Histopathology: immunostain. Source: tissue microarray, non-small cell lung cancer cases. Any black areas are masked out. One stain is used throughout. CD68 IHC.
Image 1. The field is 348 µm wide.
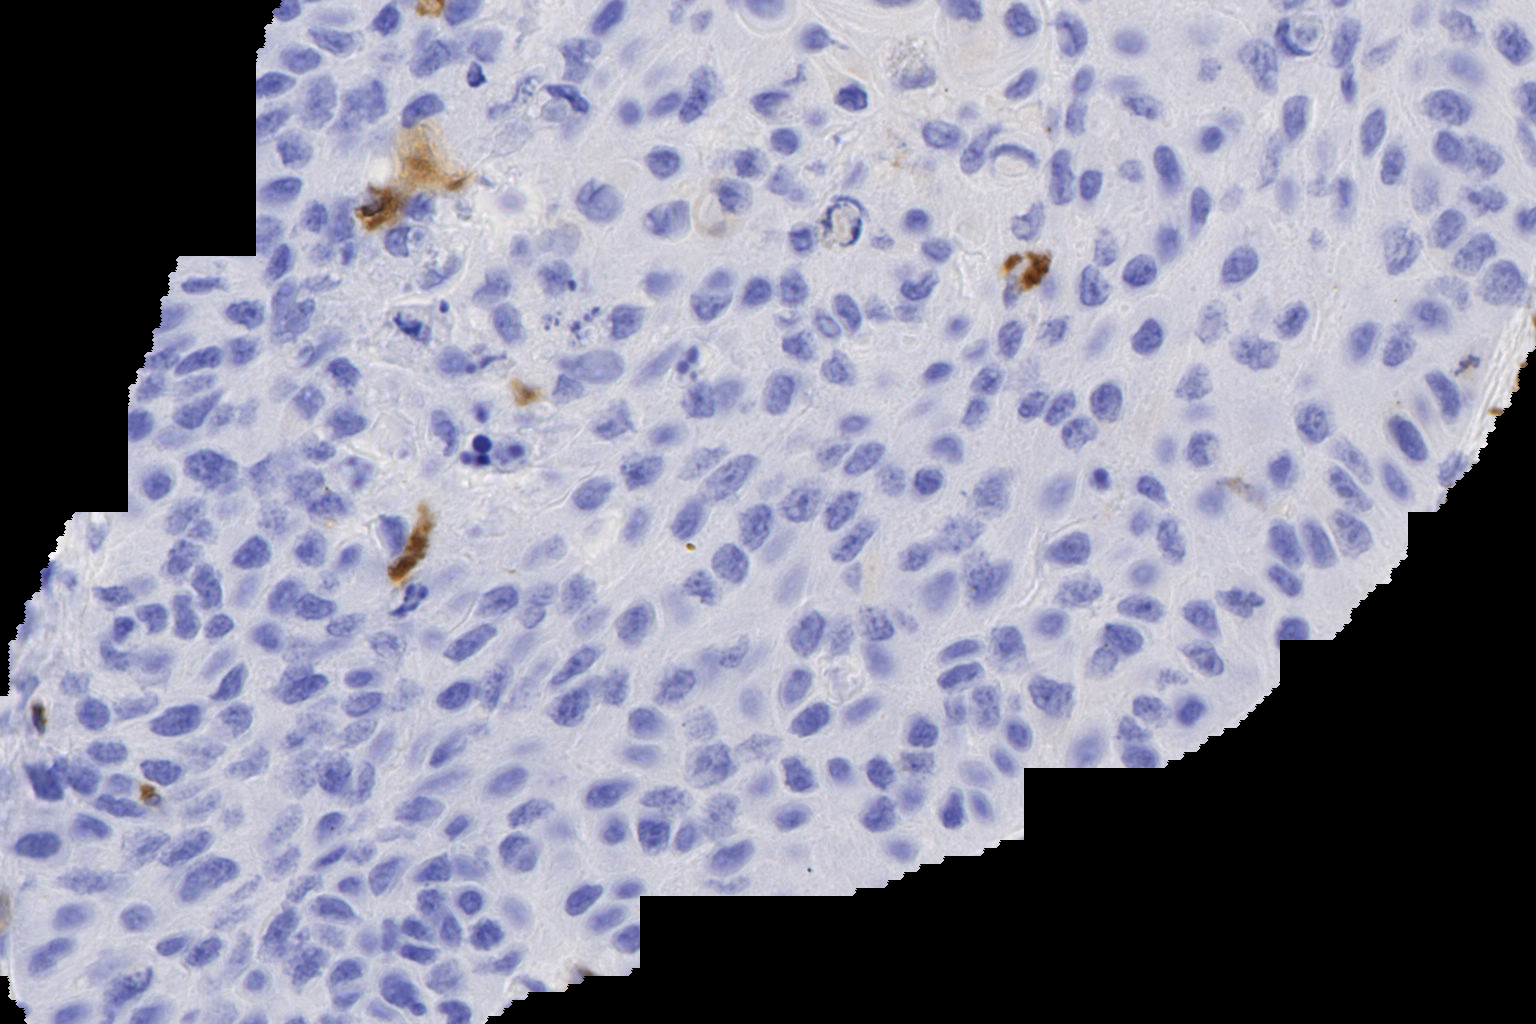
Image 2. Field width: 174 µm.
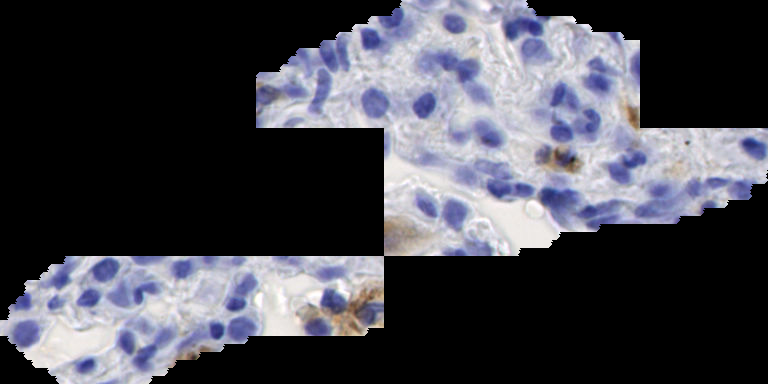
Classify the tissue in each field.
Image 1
Tumor tissue.
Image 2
Alveoli.